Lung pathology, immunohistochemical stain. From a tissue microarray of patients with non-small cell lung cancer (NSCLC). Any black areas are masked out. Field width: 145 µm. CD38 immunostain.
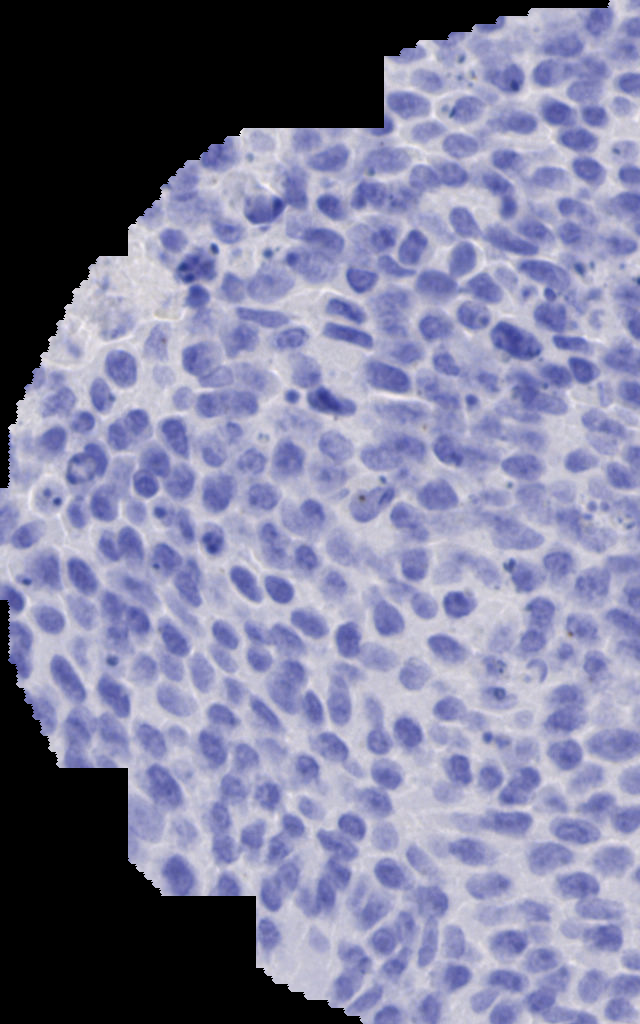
Predominantly tumor tissue.